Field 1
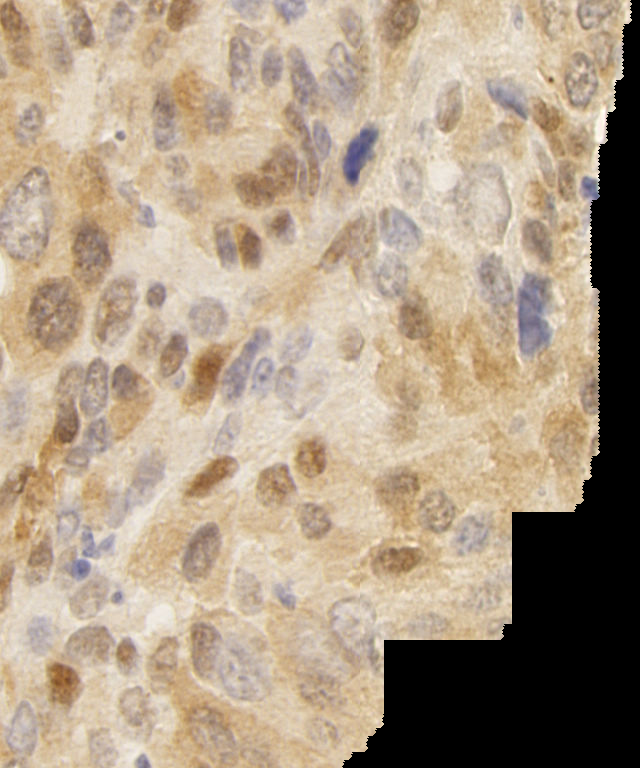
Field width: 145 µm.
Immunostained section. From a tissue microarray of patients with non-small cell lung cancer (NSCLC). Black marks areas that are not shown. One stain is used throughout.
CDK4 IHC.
The field consists mainly of tumor cells.
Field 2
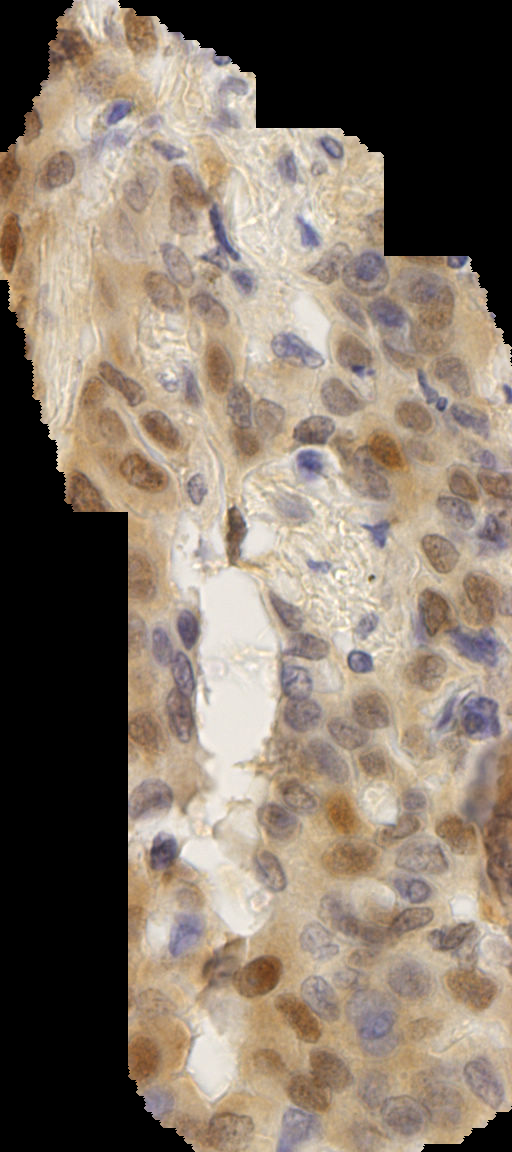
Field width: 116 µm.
The region was marked as tumor cells.
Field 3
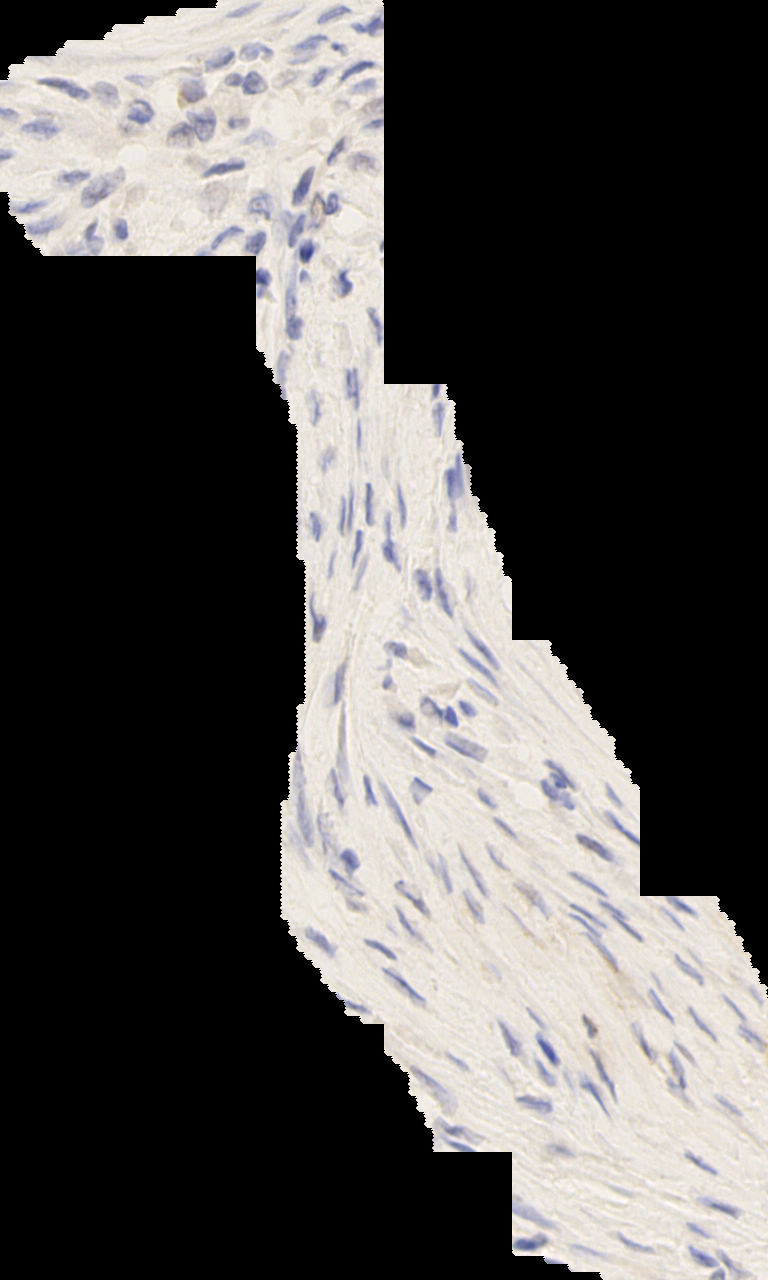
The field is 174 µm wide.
Stromal tissue.